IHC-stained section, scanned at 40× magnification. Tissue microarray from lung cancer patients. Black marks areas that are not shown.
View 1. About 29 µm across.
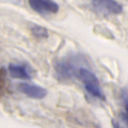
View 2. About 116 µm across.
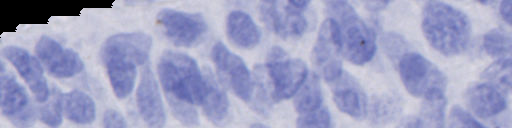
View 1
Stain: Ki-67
Tissue: alveoli
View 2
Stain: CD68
Tissue: tumor